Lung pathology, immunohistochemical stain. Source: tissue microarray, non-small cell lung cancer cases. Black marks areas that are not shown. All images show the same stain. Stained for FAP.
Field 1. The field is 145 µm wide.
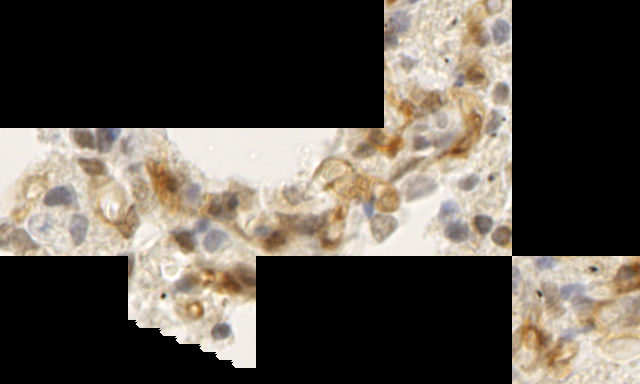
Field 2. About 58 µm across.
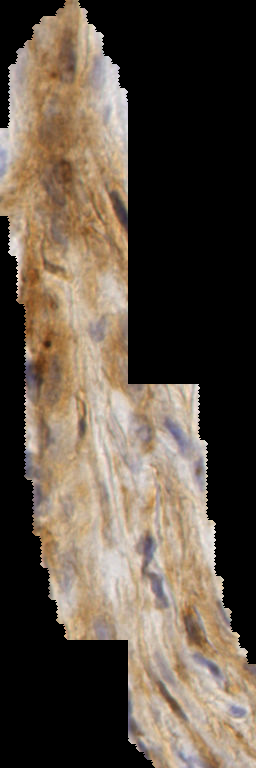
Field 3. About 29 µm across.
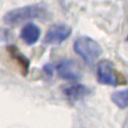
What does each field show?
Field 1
Alveoli.
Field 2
Stroma.
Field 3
Alveoli.